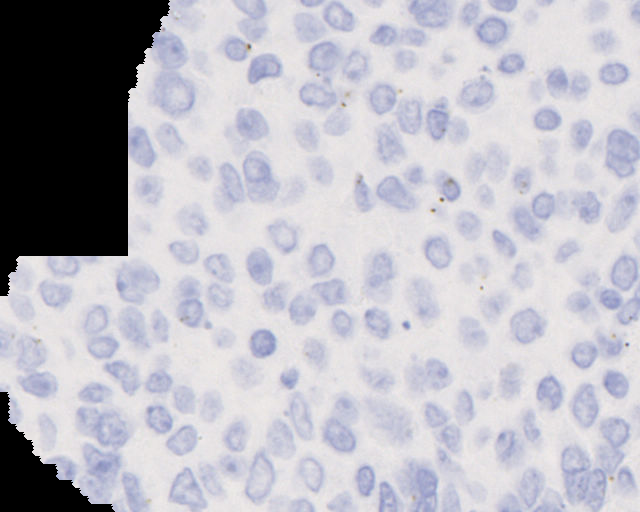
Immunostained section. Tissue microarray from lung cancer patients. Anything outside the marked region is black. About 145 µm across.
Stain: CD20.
The field consists mainly of tumor cells.